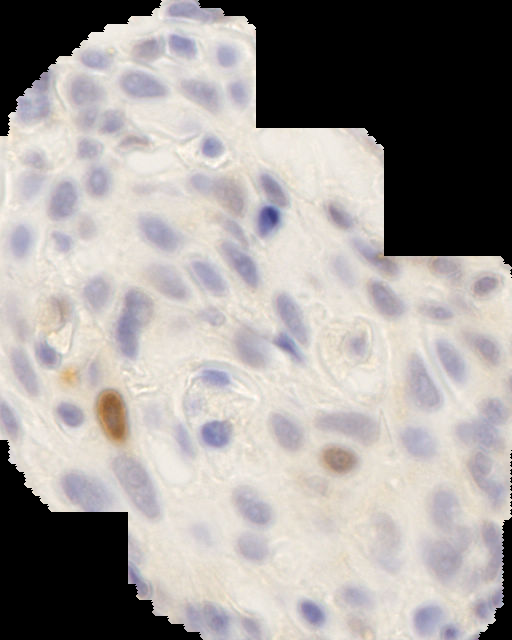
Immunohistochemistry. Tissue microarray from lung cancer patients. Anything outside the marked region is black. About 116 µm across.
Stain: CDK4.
The field consists mainly of tumor tissue.